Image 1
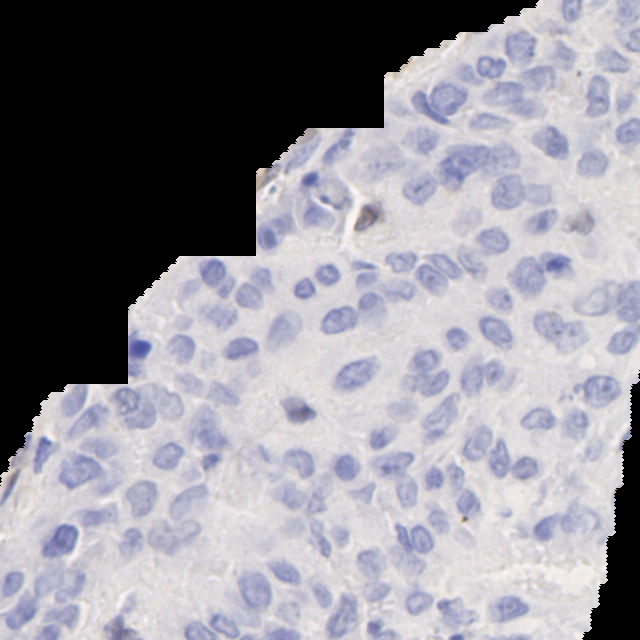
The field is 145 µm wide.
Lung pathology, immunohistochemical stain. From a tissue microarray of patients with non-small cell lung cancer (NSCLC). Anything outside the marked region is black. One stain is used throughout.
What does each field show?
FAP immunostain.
Tumor.
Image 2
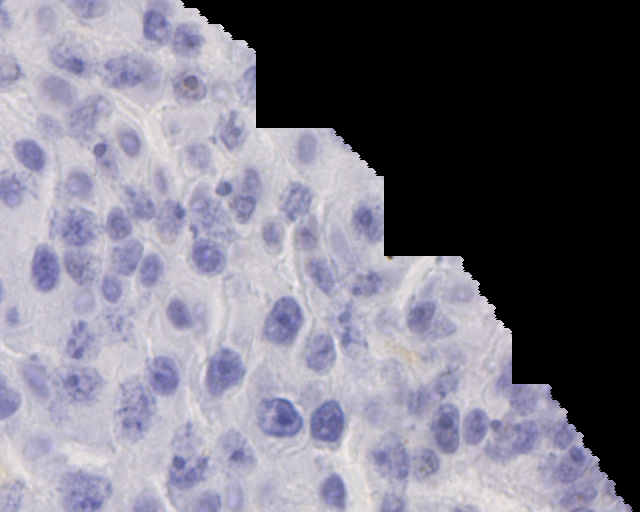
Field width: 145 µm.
Tumor.